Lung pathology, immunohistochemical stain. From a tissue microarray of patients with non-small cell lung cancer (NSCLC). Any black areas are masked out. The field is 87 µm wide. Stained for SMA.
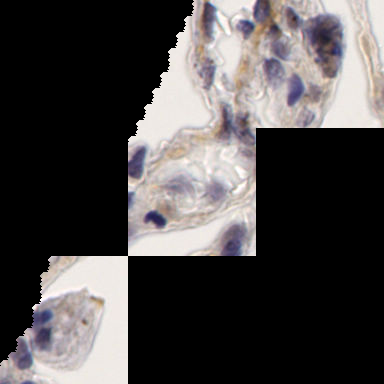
Alveolar tissue.